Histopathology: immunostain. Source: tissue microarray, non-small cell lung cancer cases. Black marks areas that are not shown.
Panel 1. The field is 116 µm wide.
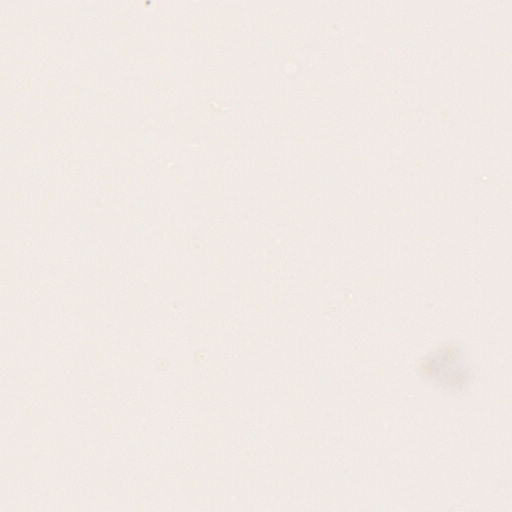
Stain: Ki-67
Tissue: background
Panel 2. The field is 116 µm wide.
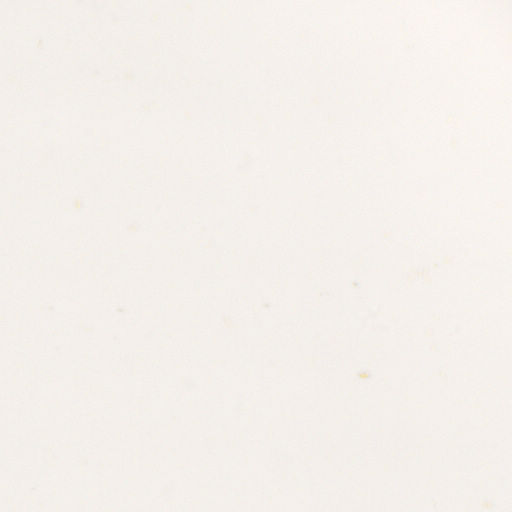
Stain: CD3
Tissue: background
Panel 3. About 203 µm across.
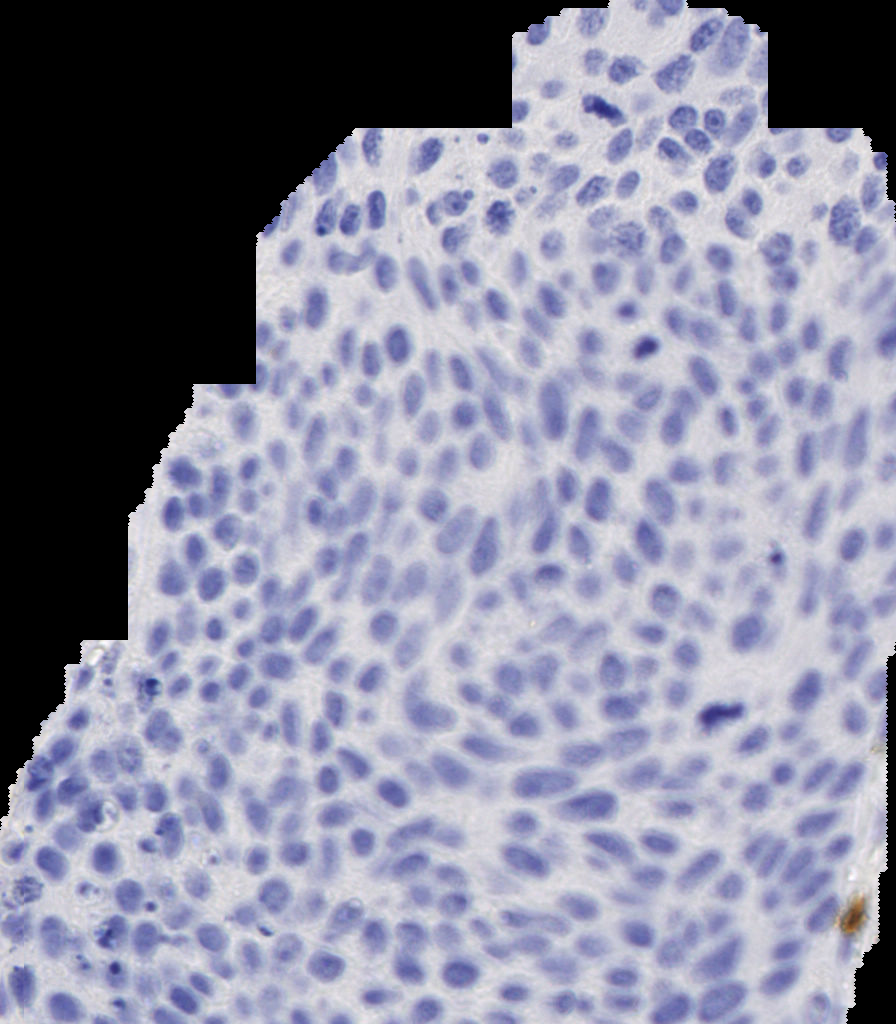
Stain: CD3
Tissue: tumor